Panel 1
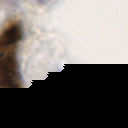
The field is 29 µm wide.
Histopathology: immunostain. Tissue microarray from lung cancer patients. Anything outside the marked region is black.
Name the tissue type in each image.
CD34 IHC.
Alveoli.
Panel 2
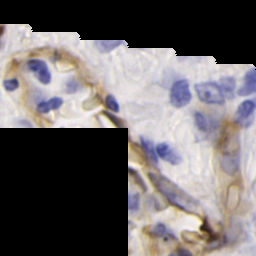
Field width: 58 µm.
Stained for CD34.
Alveoli.
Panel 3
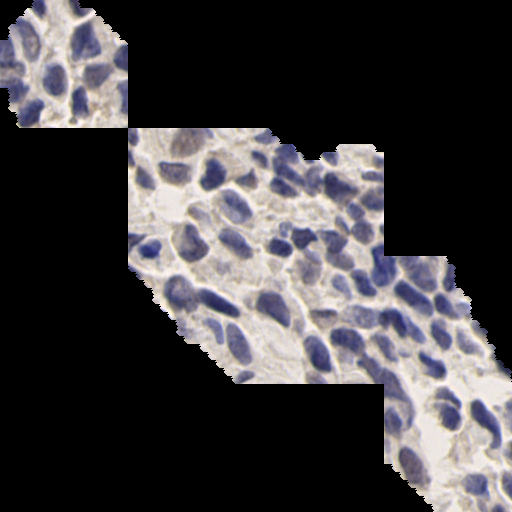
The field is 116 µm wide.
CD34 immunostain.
Tumor.